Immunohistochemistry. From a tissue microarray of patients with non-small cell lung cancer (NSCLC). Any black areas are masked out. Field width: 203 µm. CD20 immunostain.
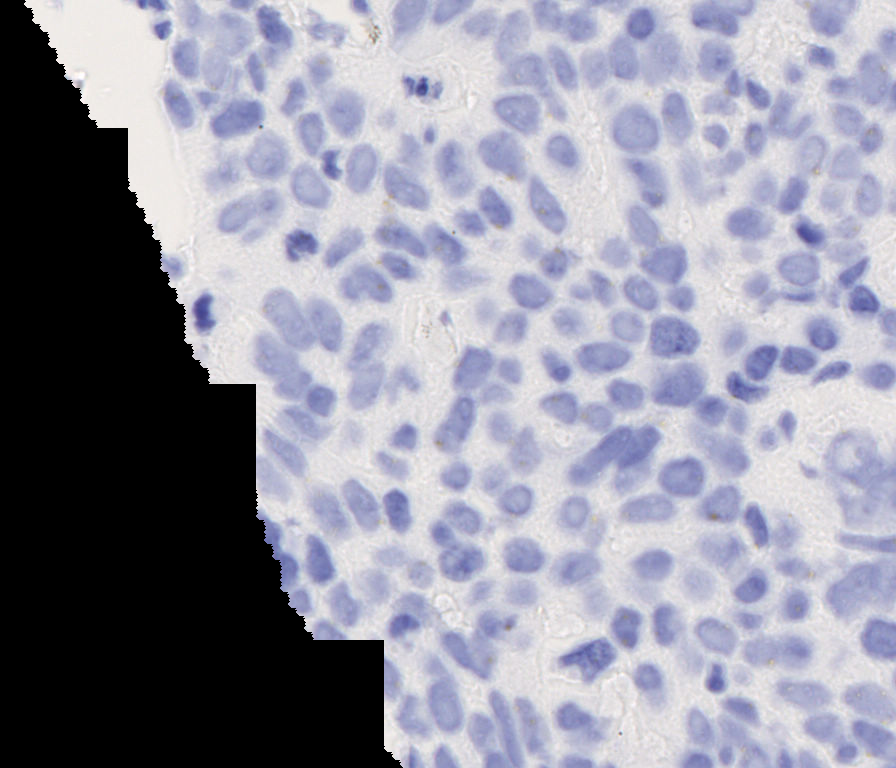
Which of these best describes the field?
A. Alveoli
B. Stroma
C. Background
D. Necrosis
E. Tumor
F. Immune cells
E. Tumor